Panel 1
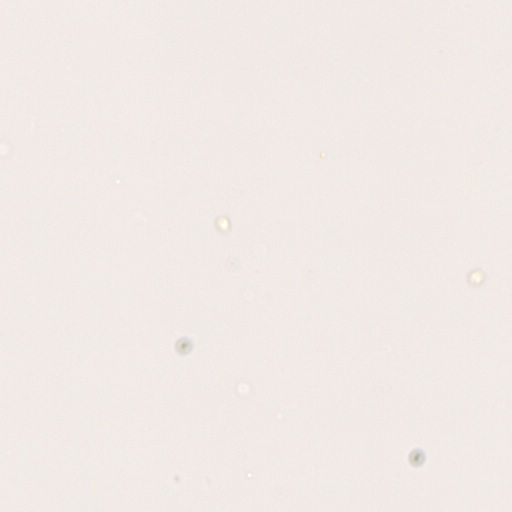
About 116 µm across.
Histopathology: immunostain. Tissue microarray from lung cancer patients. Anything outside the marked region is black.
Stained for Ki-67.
Labeled "background".
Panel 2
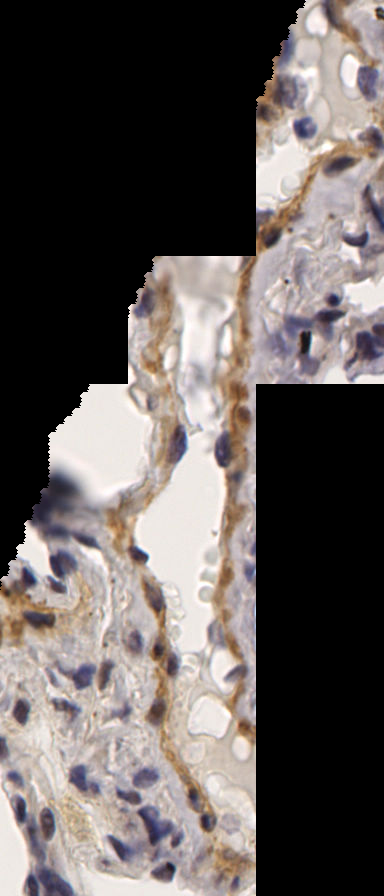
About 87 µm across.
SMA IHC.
The region was marked as alveoli.